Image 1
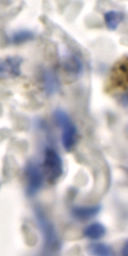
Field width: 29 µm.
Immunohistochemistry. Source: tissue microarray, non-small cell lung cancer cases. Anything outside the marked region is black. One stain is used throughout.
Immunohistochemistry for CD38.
{"tissue": "alveoli"}
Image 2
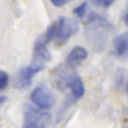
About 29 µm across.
{"tissue": "alveoli"}
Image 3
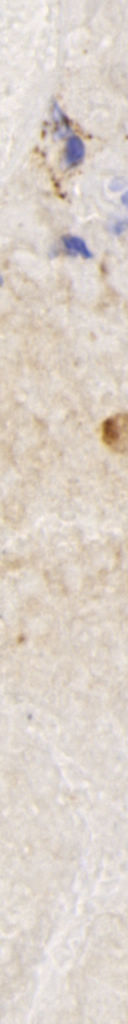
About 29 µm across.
{"tissue": "necrosis"}